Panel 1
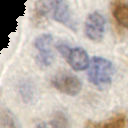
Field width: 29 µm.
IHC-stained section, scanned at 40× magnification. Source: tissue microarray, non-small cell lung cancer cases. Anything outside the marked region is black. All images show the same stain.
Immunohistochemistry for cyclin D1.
The region was marked as tumor.
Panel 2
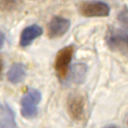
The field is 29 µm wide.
Predominantly alveolar tissue.
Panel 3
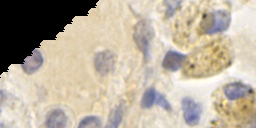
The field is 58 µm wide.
Alveolar tissue.